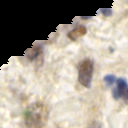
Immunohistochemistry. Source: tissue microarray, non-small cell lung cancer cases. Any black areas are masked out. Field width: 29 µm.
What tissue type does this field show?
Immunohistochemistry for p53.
Alveoli.